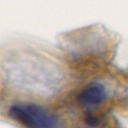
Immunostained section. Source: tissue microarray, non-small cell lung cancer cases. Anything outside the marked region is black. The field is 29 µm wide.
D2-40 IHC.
Predominantly alveolar tissue.